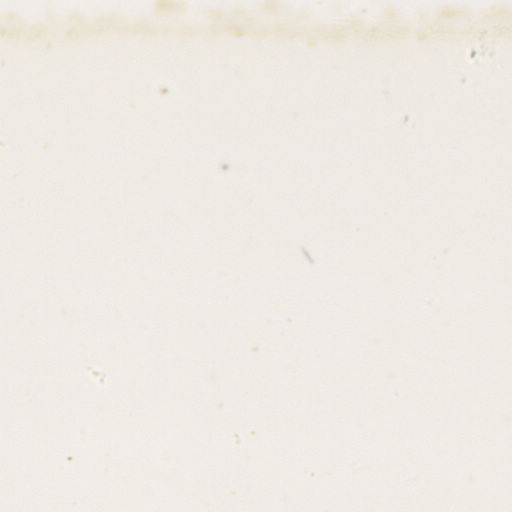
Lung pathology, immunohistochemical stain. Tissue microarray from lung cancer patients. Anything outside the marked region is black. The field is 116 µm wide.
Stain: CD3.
Tissue type: background.